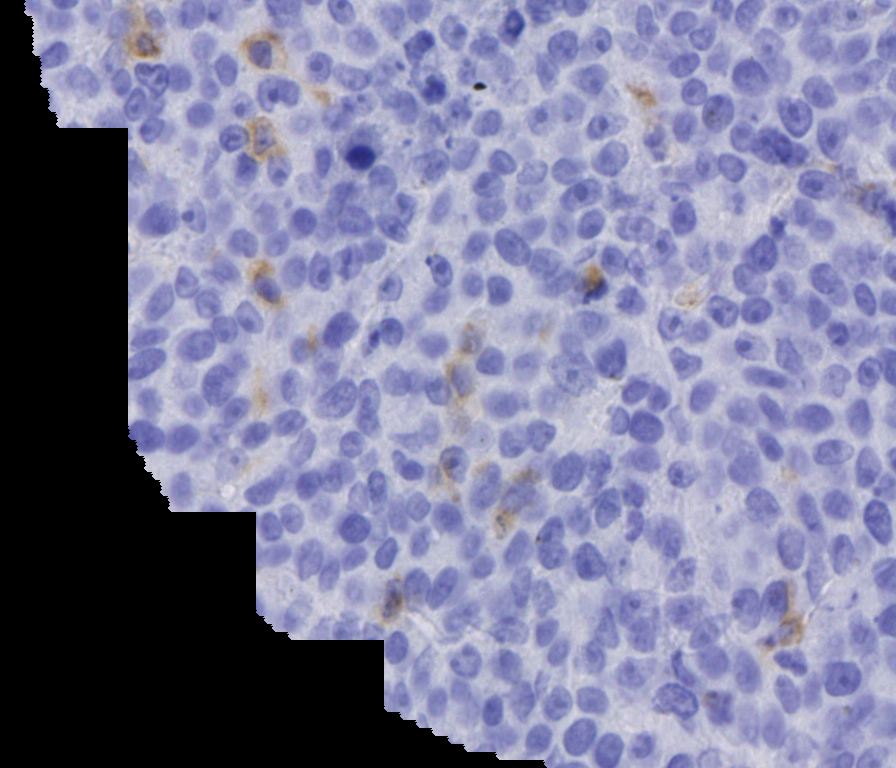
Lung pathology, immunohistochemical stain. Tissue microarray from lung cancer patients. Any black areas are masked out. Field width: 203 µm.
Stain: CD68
Tissue: tumor